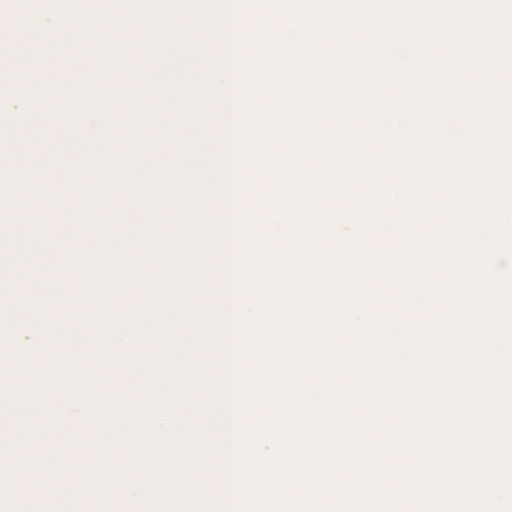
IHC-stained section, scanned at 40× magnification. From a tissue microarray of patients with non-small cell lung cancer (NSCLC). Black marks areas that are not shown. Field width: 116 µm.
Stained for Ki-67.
Background.